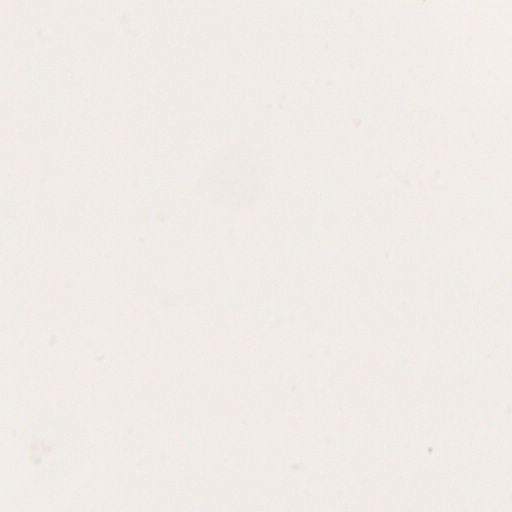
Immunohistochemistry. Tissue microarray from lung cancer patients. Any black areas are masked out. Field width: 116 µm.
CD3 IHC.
Background.